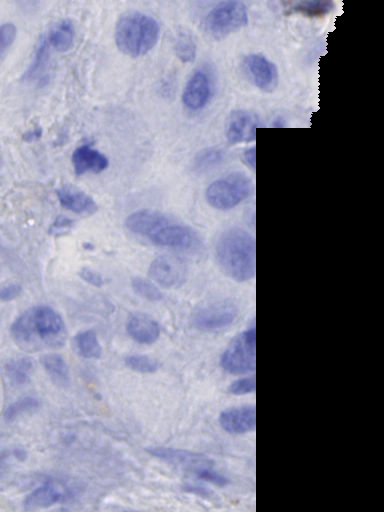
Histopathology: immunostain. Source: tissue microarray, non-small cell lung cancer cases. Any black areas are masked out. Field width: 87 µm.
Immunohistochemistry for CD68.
The field consists mainly of tumor tissue.